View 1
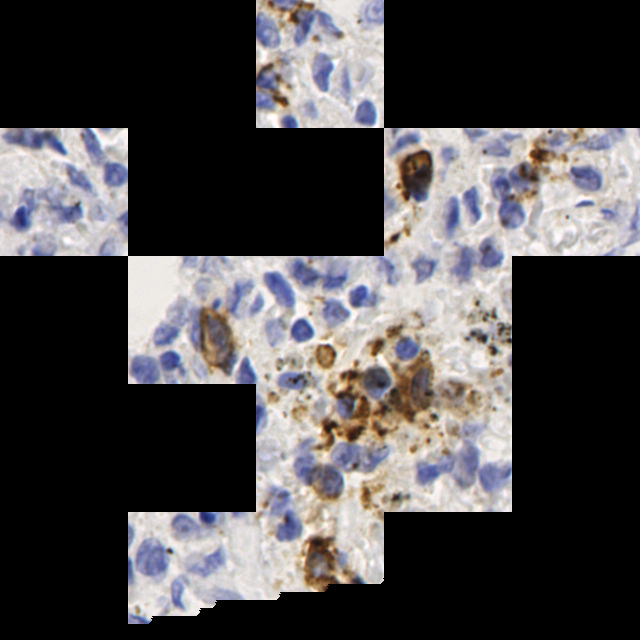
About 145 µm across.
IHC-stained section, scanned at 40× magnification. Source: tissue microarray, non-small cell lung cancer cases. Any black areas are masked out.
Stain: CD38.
The field consists mainly of alveolar tissue.
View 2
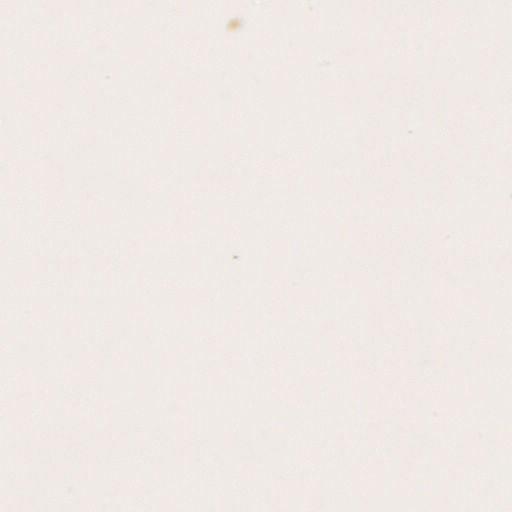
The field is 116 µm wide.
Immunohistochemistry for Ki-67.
Background.
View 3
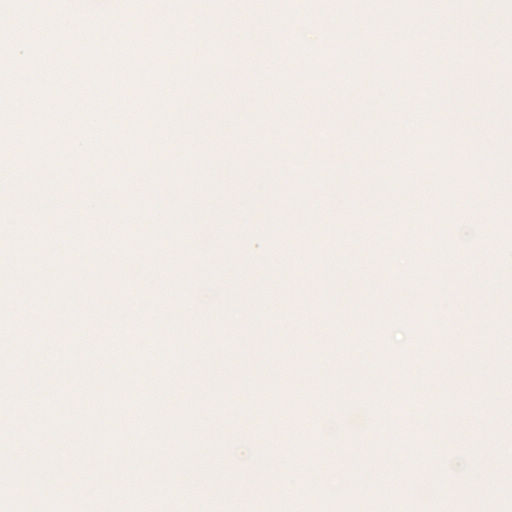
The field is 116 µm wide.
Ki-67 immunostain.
Tissue type: background.